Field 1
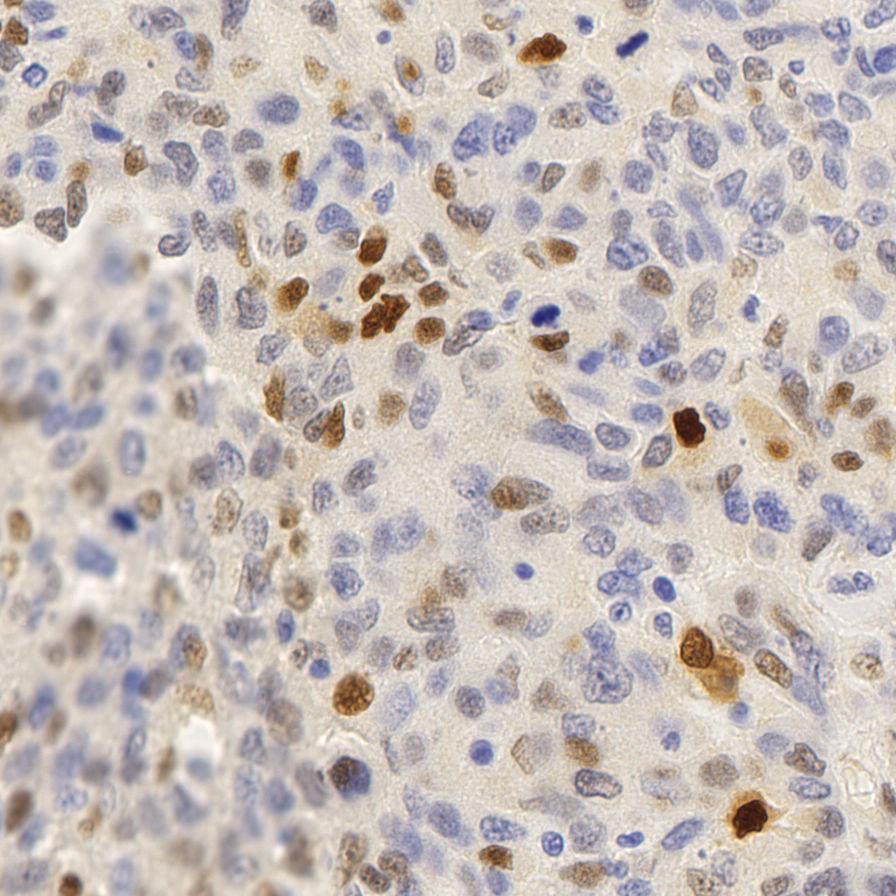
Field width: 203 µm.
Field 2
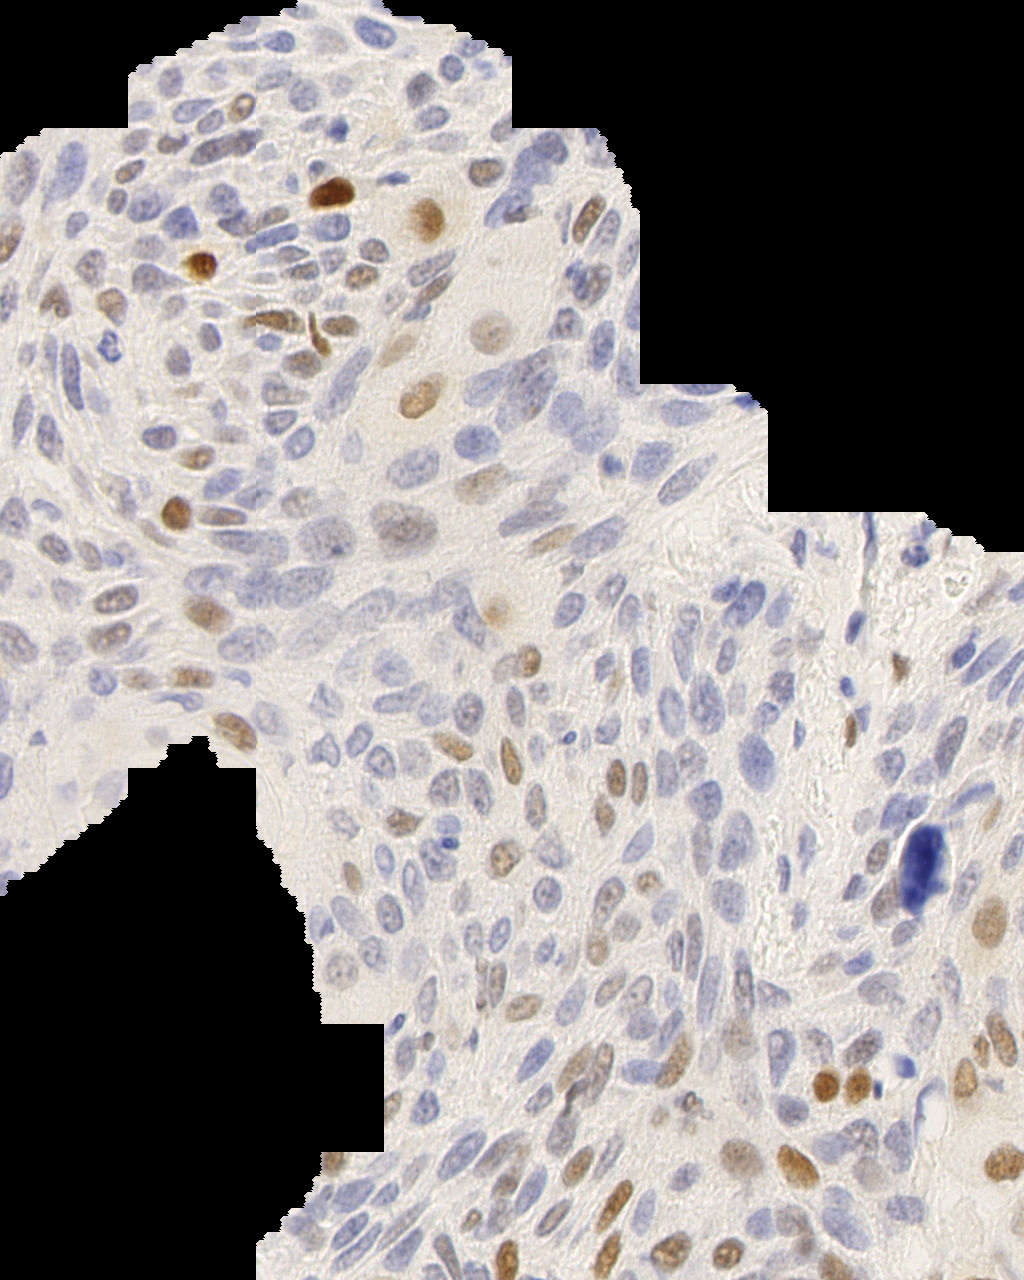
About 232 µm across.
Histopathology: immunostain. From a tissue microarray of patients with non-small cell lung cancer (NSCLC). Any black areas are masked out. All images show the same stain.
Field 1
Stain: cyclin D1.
Predominantly tumor tissue.
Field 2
This field shows tumor tissue.